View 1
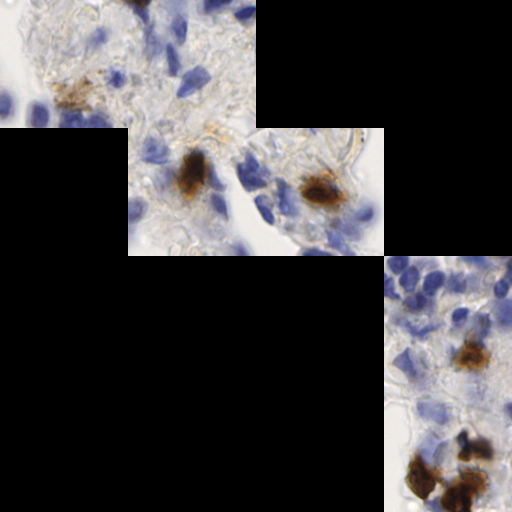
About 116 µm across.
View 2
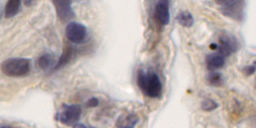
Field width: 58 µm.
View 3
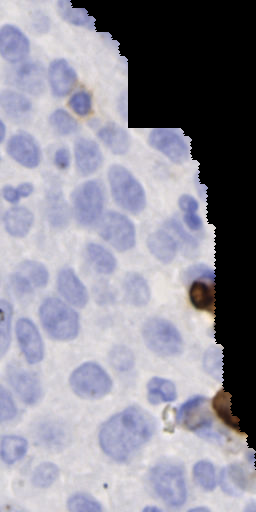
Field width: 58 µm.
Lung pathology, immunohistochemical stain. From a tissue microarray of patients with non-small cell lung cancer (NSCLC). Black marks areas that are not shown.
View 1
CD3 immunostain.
The field consists mainly of alveoli.
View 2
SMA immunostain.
Tissue type: alveoli.
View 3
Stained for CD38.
Tumor cells.